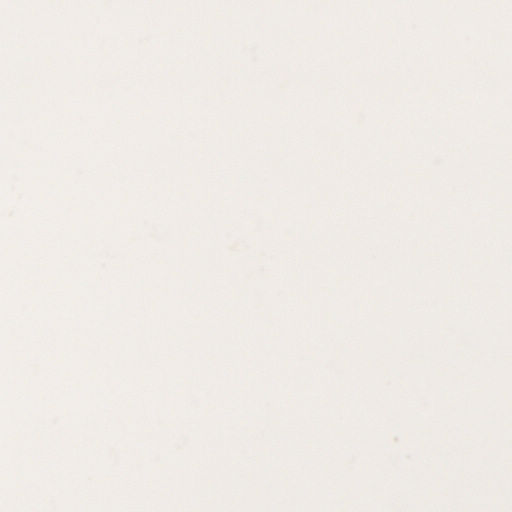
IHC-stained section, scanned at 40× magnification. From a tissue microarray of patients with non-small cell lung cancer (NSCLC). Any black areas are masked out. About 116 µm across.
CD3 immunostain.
Labeled "background".